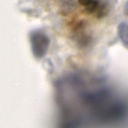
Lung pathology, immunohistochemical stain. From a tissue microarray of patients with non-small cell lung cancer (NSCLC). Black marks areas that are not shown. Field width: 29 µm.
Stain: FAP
Tissue: alveoli